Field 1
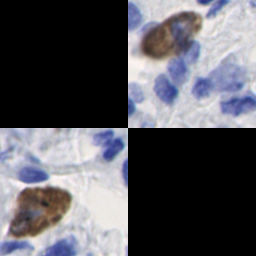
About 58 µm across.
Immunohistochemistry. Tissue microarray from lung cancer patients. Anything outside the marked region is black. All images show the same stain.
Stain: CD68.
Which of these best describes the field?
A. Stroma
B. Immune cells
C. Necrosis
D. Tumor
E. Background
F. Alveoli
F. Alveoli
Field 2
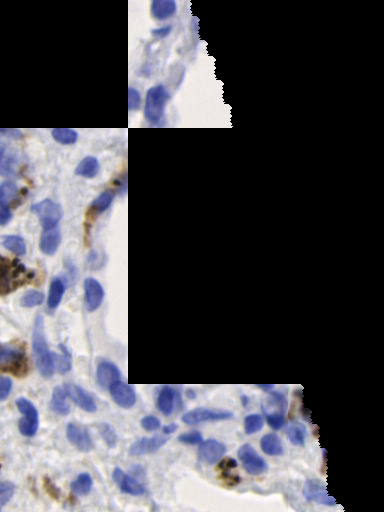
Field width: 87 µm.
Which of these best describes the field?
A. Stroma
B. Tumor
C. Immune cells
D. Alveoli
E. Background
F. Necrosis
D. Alveoli